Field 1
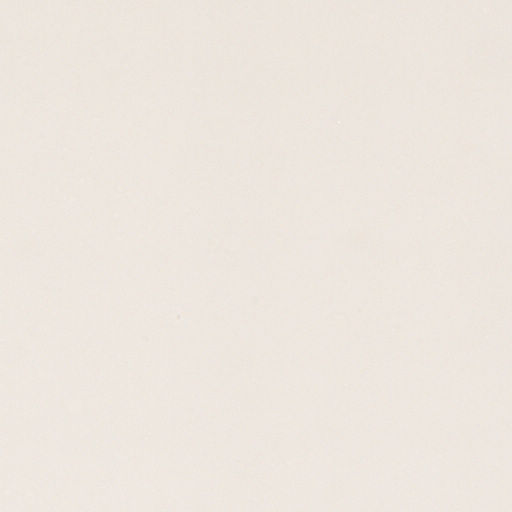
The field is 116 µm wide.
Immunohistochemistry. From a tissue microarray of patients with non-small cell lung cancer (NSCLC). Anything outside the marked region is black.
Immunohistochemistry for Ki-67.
Tissue type: background.
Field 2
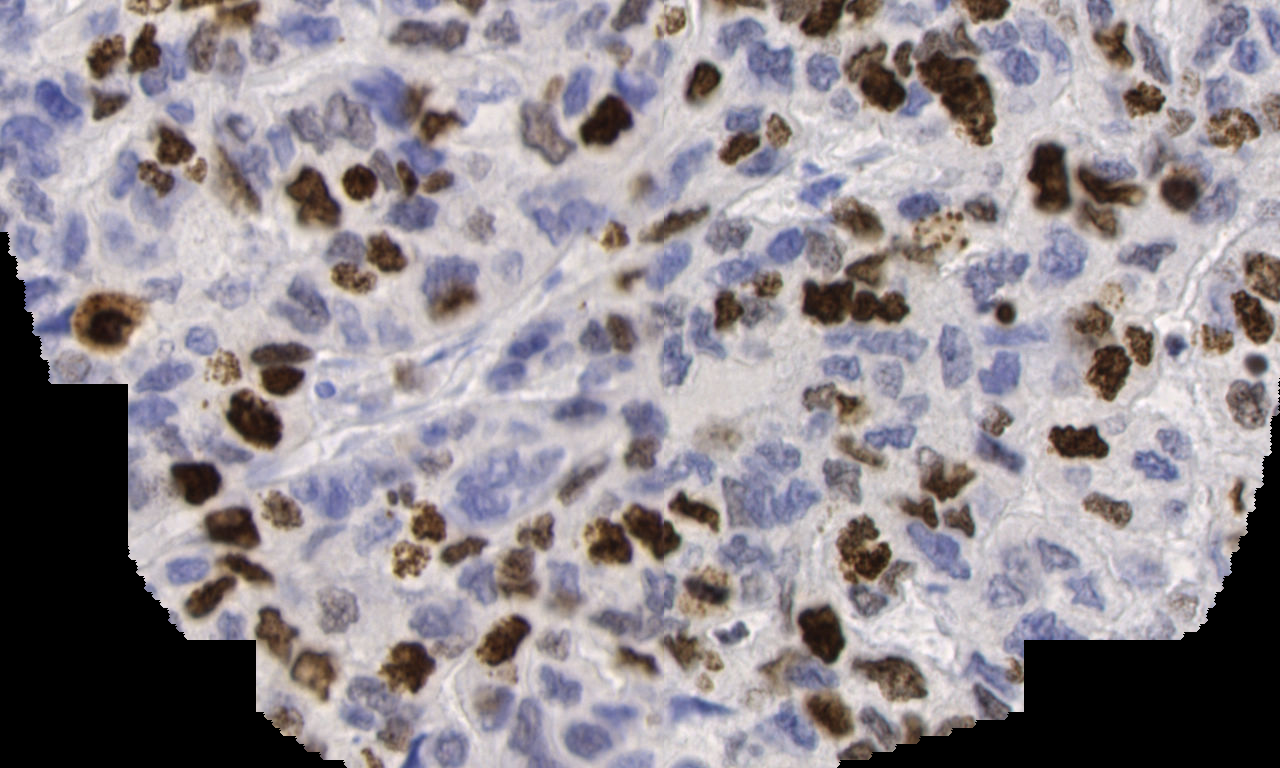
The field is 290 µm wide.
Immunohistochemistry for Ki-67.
The region was marked as tumor cells.
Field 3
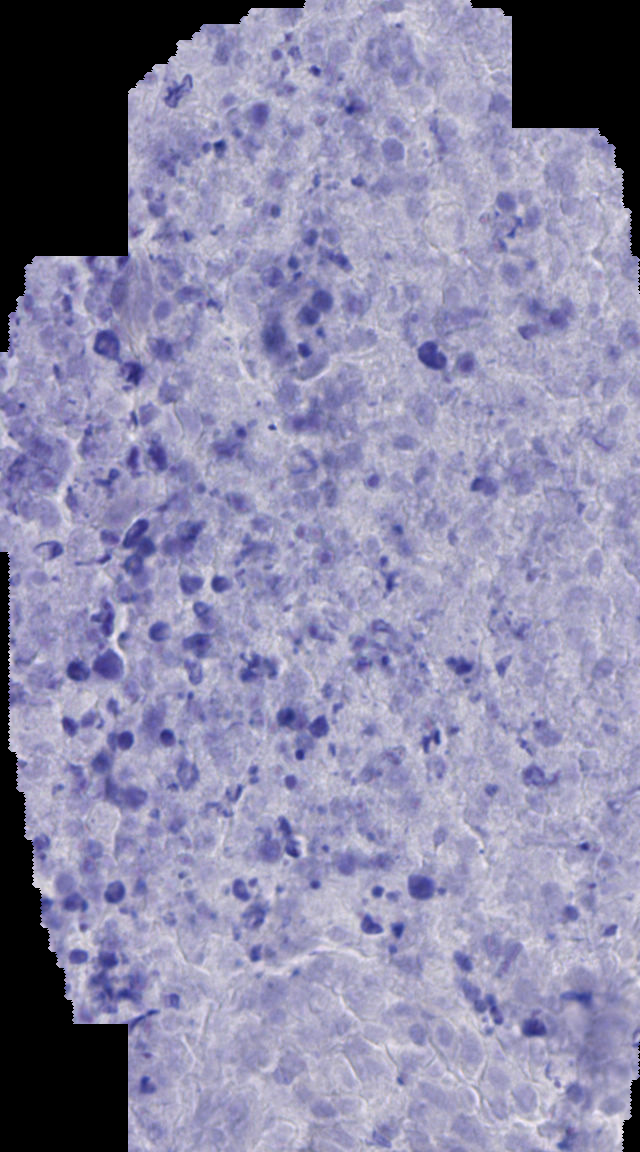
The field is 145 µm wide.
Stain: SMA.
Tissue type: necrosis.